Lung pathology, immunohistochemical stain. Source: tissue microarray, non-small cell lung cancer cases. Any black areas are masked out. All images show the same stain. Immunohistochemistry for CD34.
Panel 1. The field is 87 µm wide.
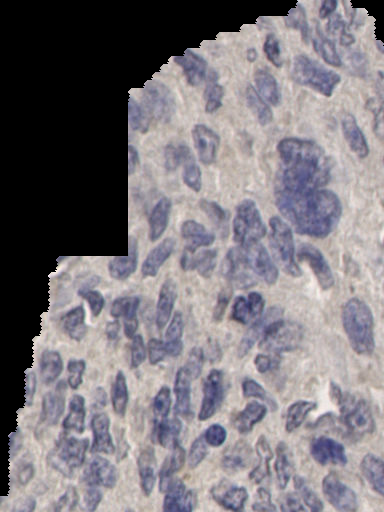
Tissue: tumor
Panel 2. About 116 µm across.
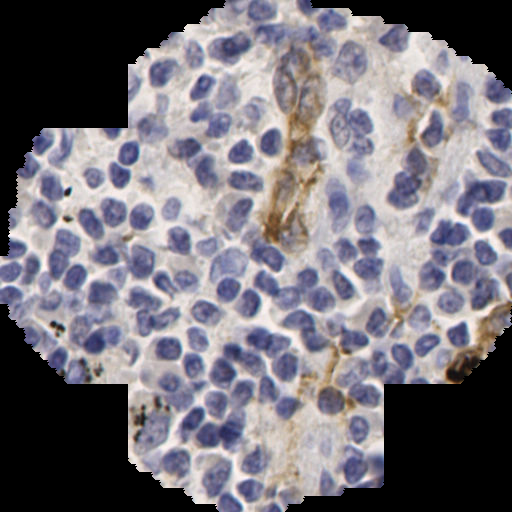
Tissue: immune cells